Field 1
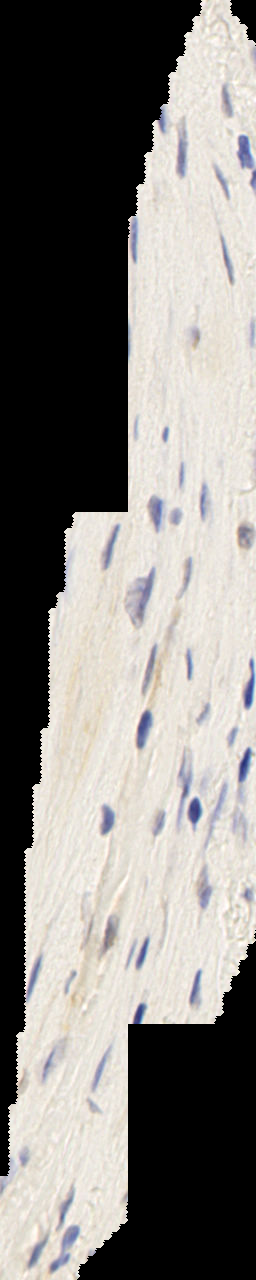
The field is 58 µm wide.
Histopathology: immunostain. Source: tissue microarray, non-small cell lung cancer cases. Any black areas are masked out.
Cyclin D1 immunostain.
Predominantly stroma.
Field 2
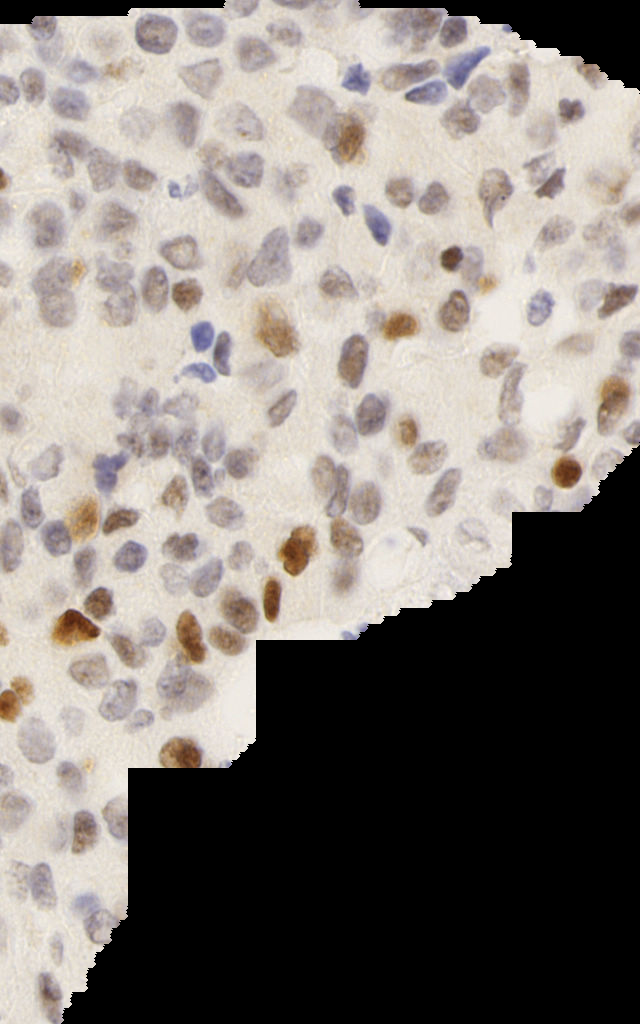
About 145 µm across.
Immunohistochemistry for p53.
The field consists mainly of tumor tissue.
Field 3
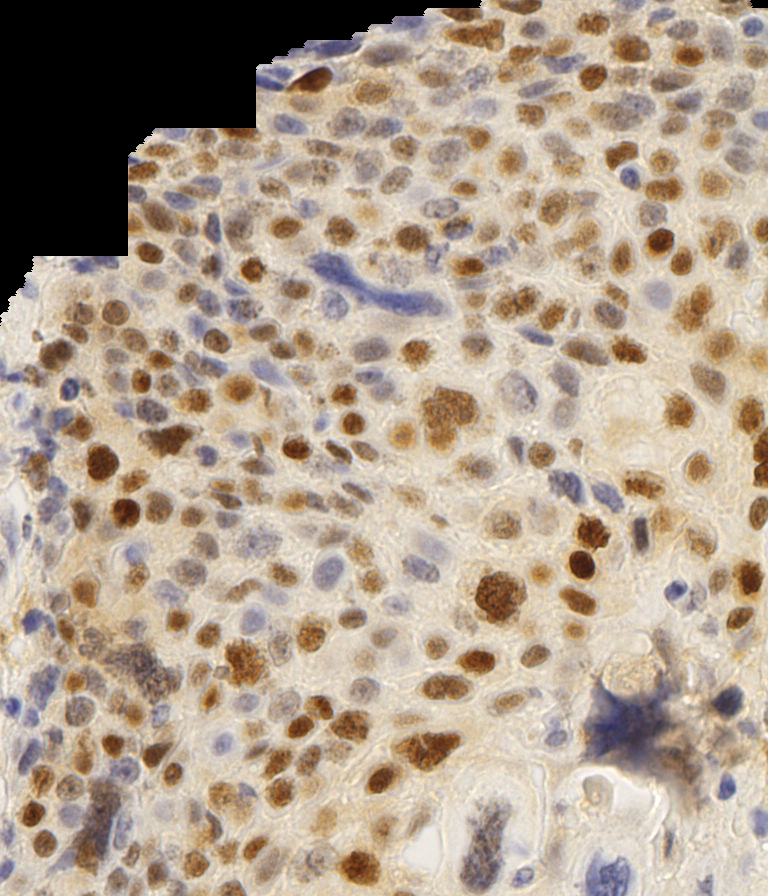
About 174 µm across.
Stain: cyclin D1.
Tissue type: tumor tissue.